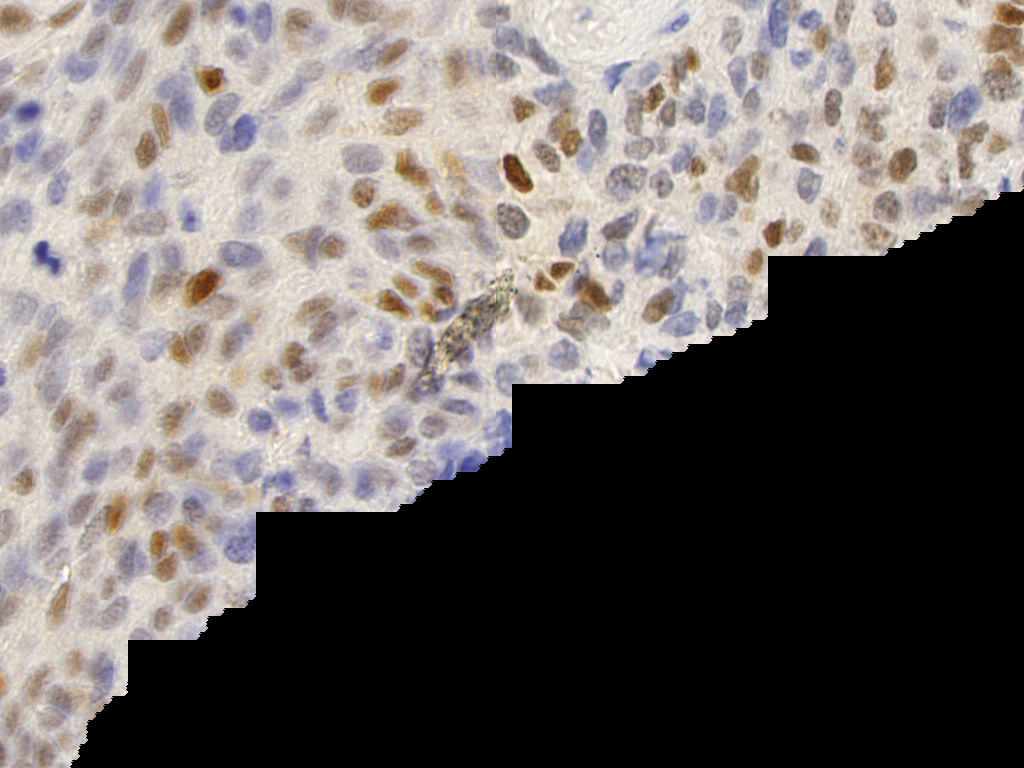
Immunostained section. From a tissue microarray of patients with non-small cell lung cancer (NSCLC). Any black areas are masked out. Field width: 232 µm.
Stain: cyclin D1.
The region was marked as tumor tissue.